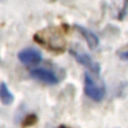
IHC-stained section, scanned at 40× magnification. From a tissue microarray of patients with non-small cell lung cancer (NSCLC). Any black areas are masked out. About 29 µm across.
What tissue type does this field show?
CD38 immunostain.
Alveolar tissue.